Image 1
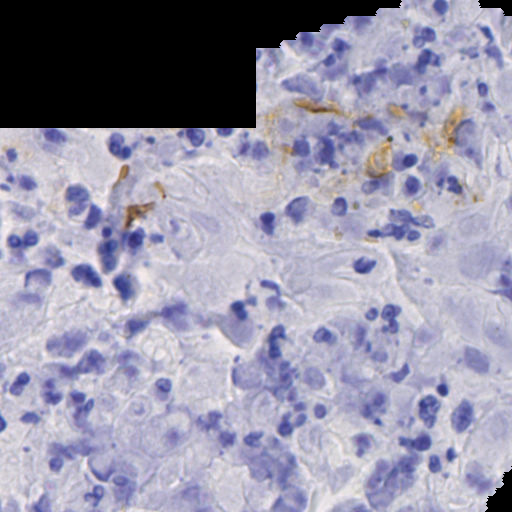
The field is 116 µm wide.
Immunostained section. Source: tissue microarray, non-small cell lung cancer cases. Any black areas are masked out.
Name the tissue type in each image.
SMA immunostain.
Necrosis.
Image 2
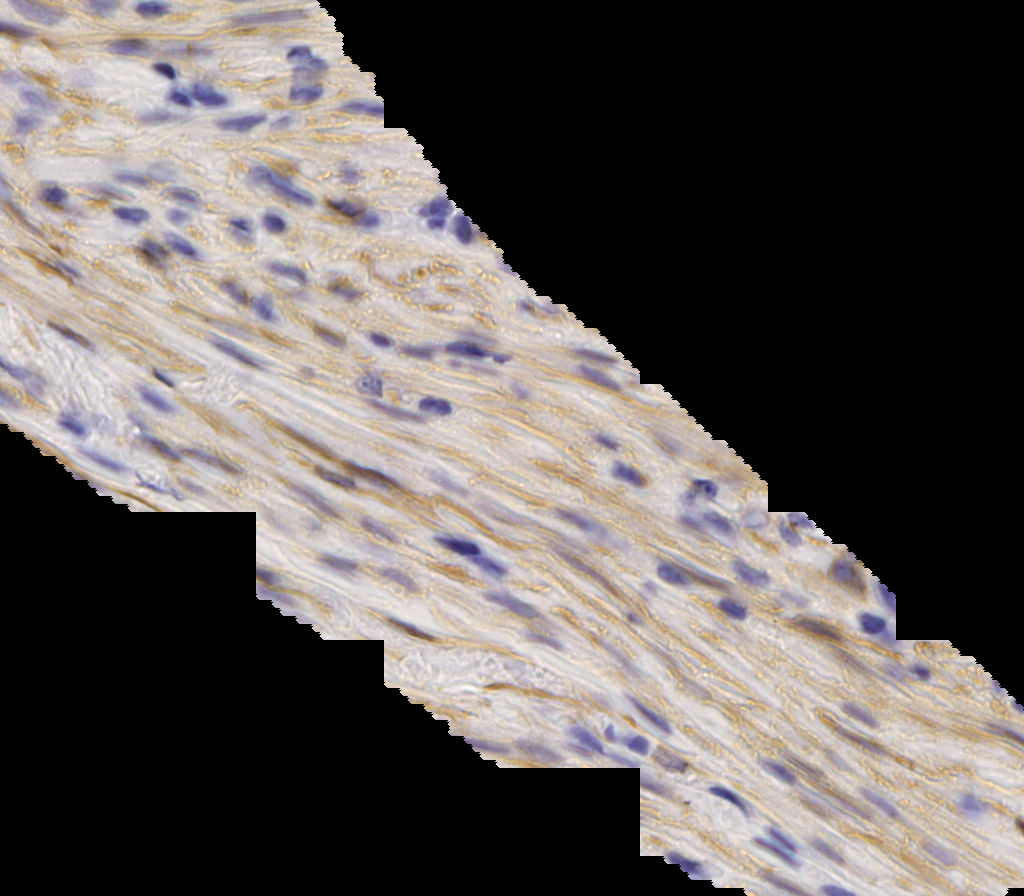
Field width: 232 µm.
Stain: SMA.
Stromal tissue.
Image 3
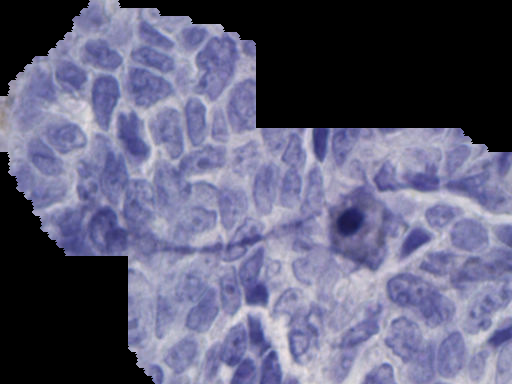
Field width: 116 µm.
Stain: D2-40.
Tumor tissue.
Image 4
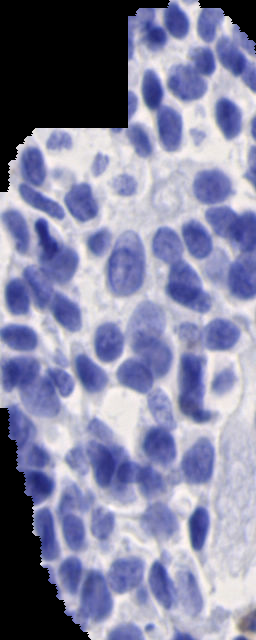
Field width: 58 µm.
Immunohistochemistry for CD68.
Tumor tissue.
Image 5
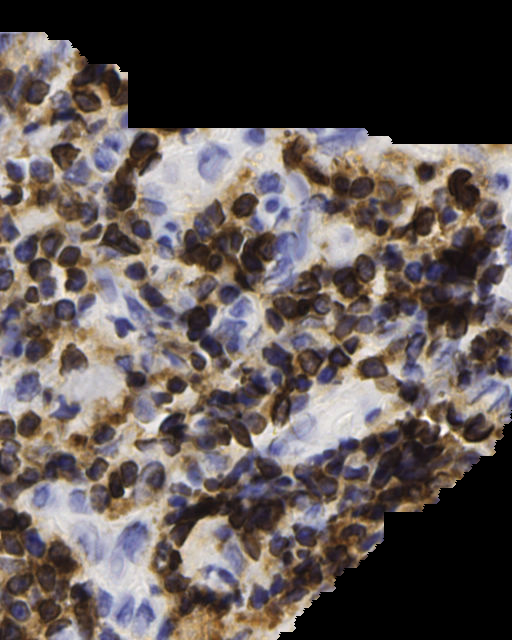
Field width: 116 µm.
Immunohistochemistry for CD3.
Immune cells.
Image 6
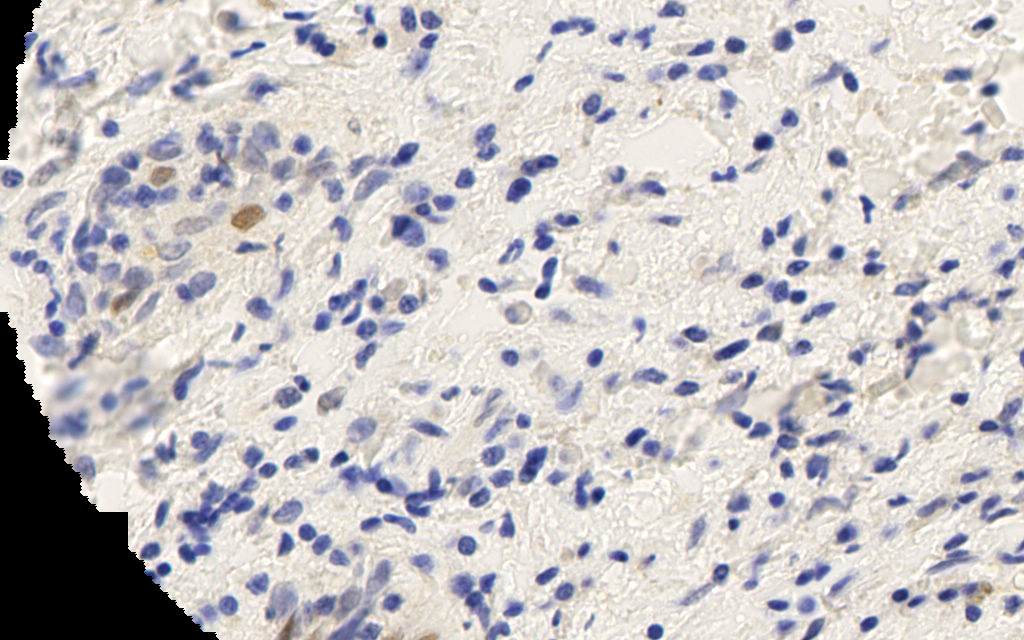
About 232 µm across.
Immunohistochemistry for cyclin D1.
Stromal tissue.